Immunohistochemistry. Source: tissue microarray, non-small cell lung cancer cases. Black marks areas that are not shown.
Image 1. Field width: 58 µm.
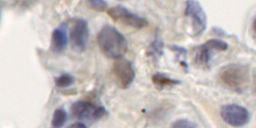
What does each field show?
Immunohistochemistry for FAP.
Alveolar tissue.
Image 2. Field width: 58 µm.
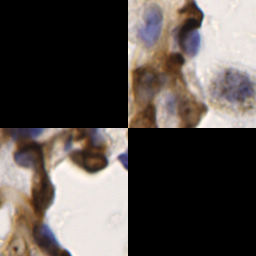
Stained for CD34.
Alveolar tissue.
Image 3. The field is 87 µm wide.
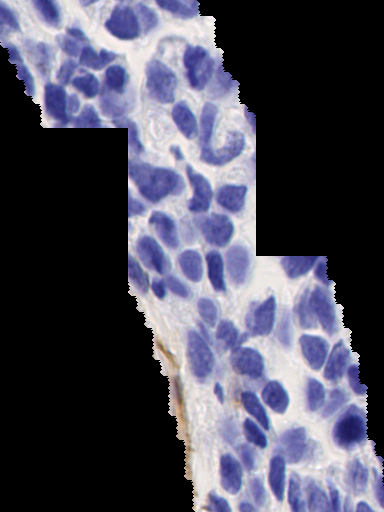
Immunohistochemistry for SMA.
Tumor tissue.
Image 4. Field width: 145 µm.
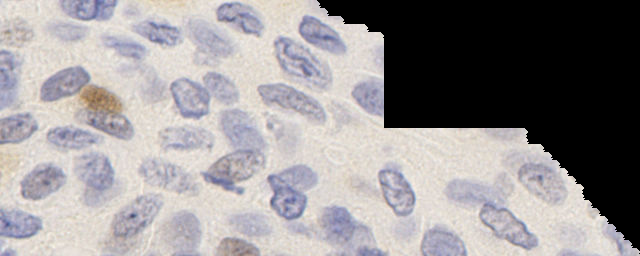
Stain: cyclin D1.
Tumor tissue.